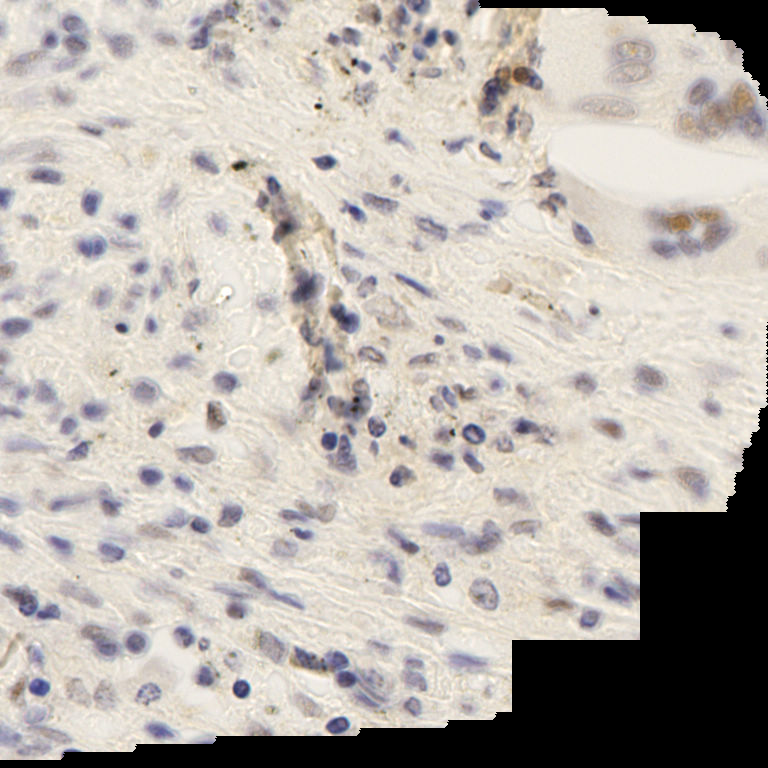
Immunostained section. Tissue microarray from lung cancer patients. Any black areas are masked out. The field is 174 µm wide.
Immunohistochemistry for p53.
The region was marked as stromal tissue.